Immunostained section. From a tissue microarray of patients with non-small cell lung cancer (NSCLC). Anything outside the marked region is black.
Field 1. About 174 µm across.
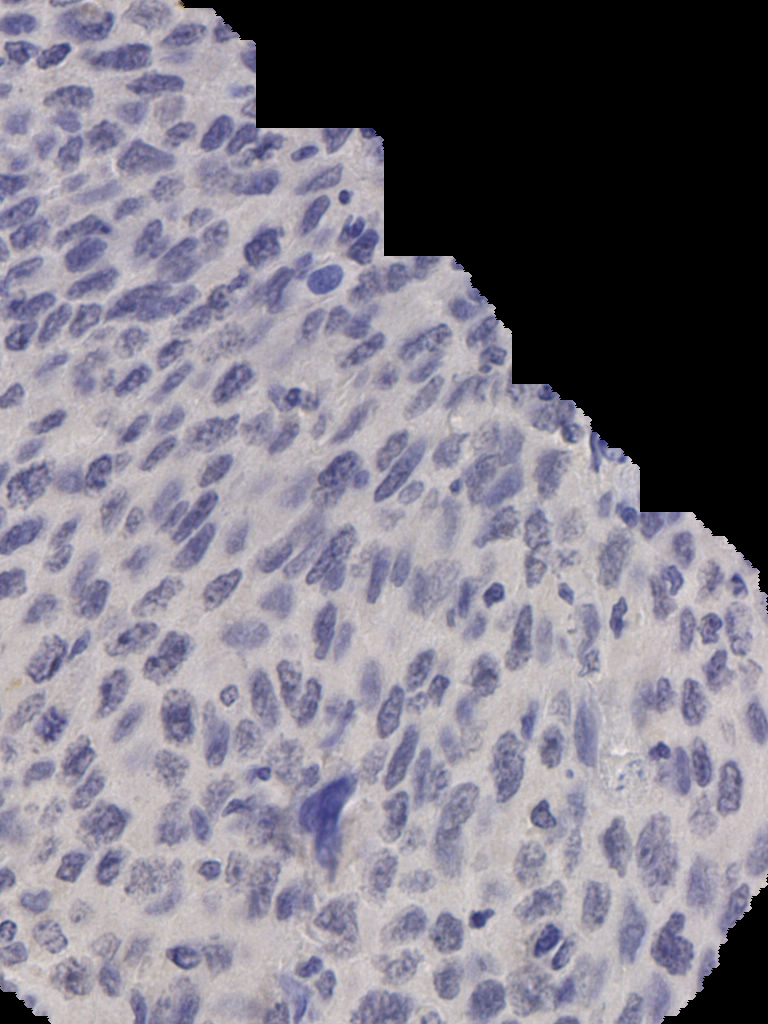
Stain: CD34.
Tissue type: tumor tissue.
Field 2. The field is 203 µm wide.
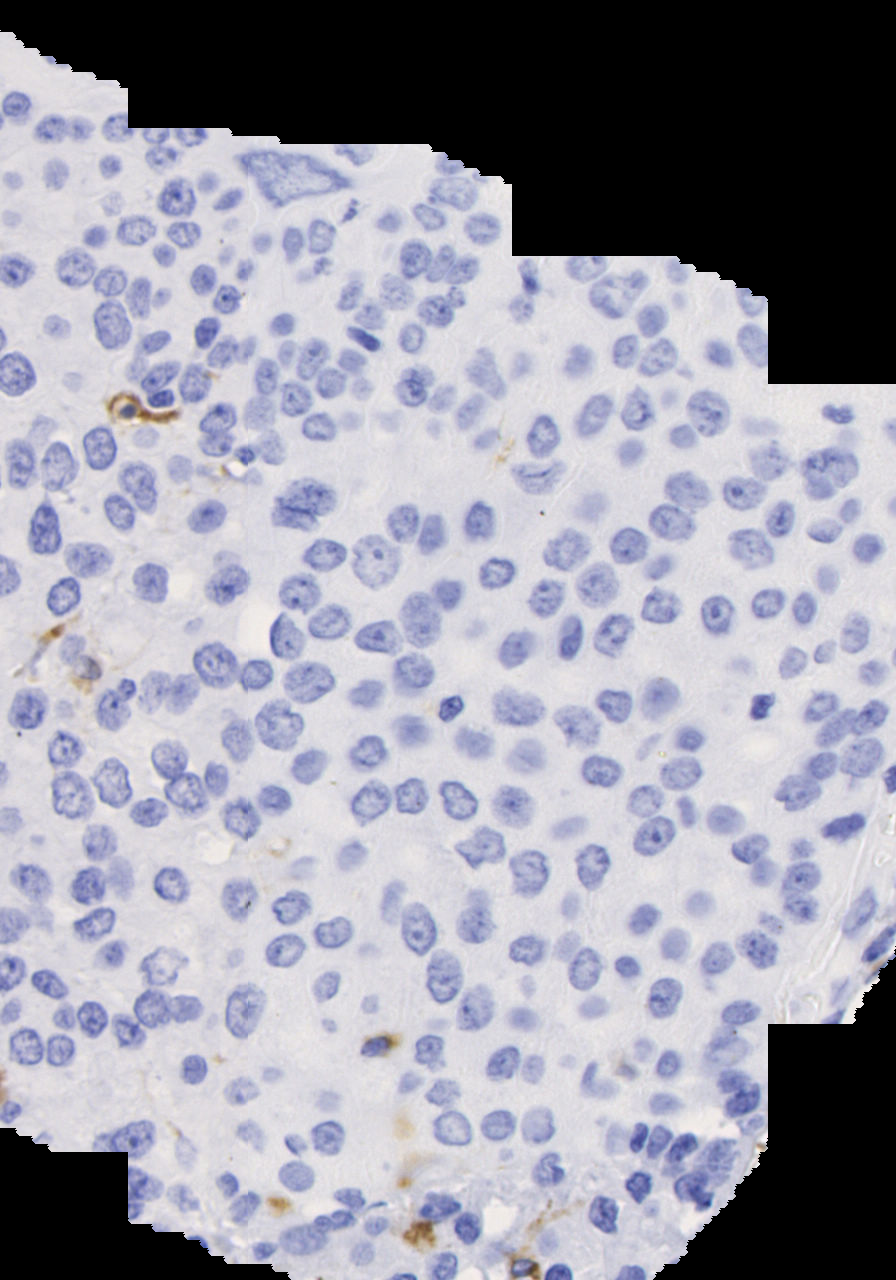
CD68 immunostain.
The region was marked as tumor tissue.
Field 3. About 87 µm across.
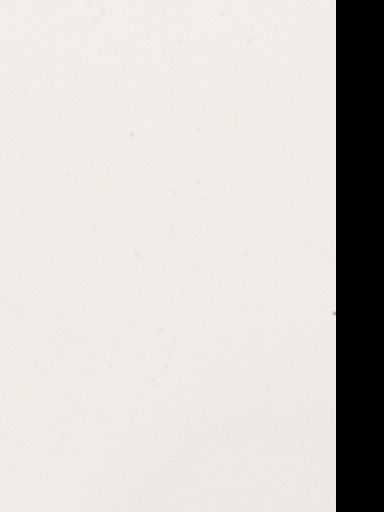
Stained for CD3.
Background.